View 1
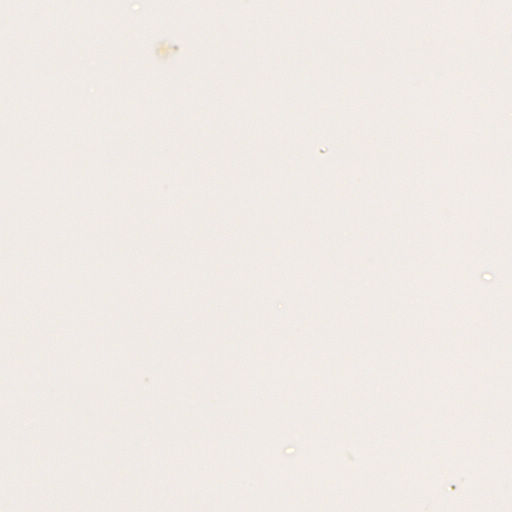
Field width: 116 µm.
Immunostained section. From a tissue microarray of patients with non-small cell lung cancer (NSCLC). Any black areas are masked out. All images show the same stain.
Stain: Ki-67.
Labeled "background".
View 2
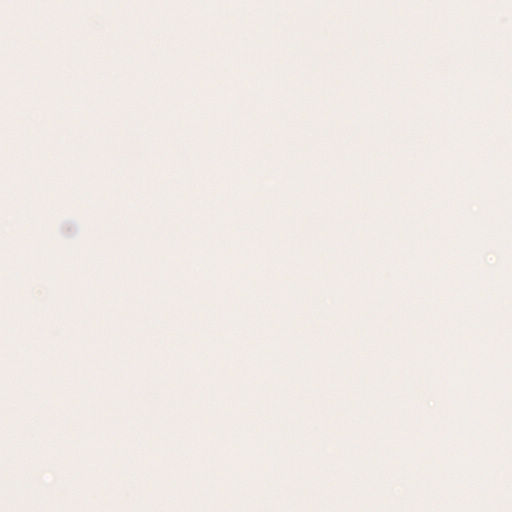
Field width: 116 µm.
Tissue type: background.
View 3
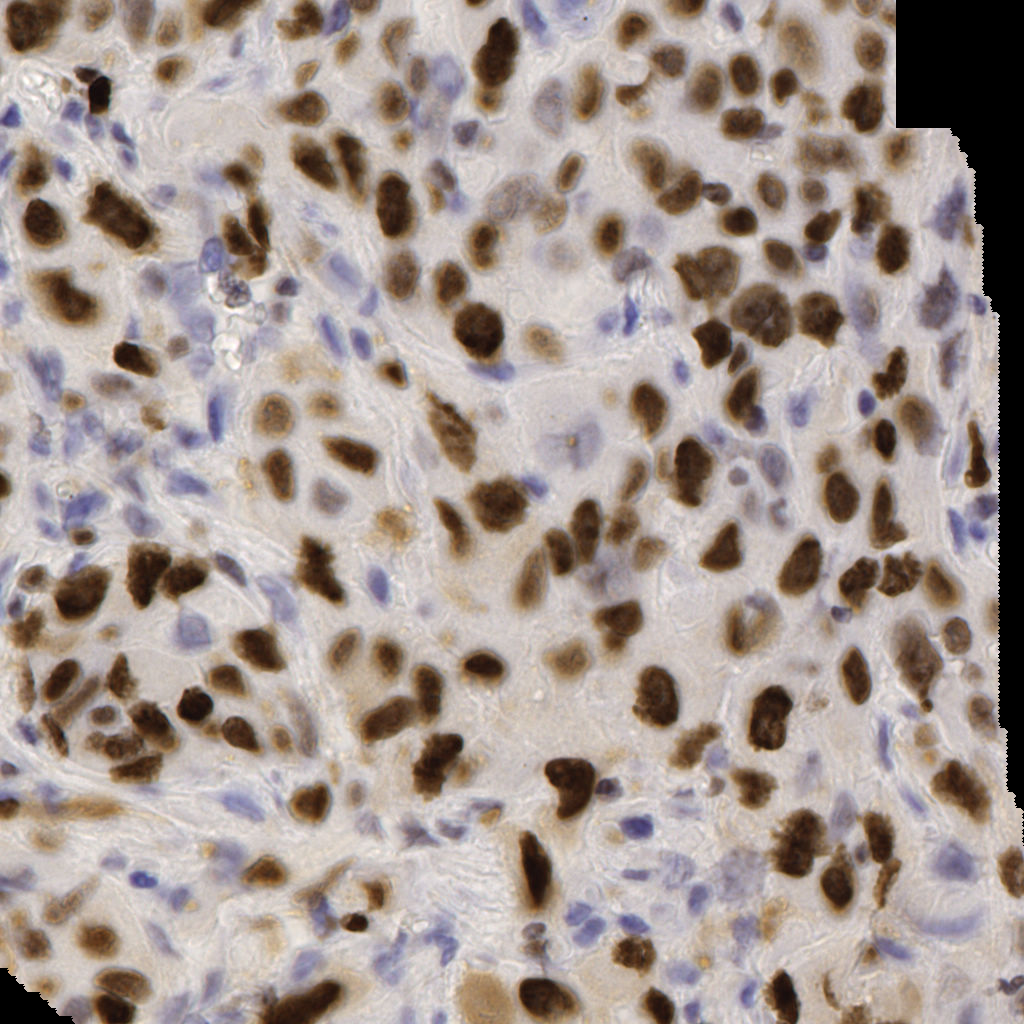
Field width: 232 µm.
Predominantly tumor tissue.